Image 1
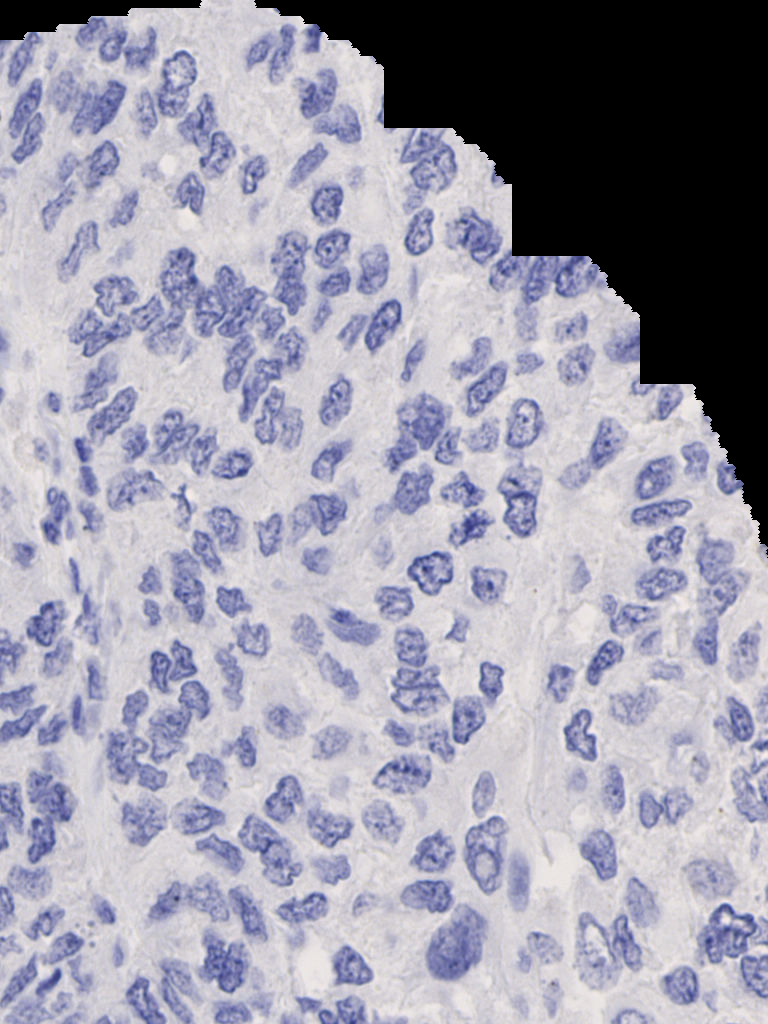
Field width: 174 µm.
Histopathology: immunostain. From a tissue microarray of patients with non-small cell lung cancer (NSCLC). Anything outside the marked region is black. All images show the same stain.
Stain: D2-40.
The region was marked as tumor cells.
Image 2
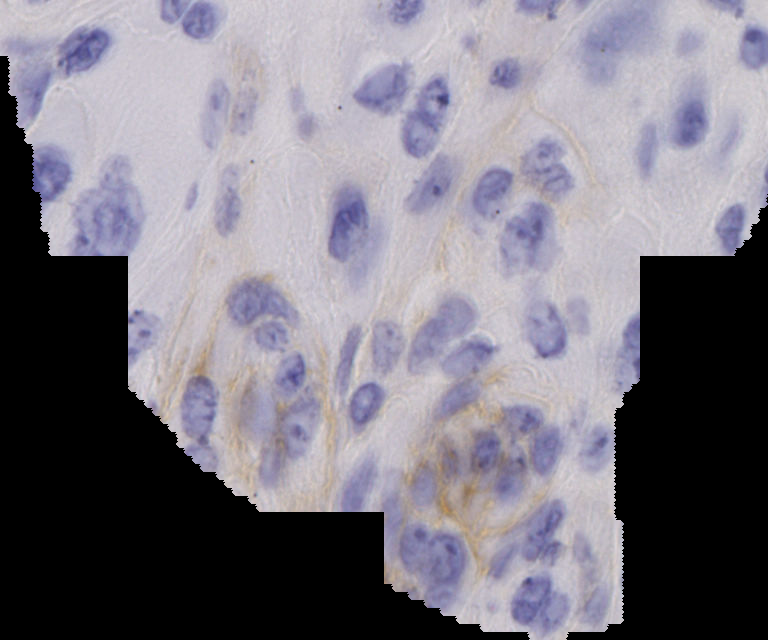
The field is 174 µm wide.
Tumor cells.